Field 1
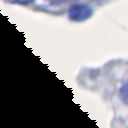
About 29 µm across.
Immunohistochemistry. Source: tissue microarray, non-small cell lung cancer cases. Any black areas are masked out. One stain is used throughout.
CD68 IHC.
The field consists mainly of alveolar tissue.
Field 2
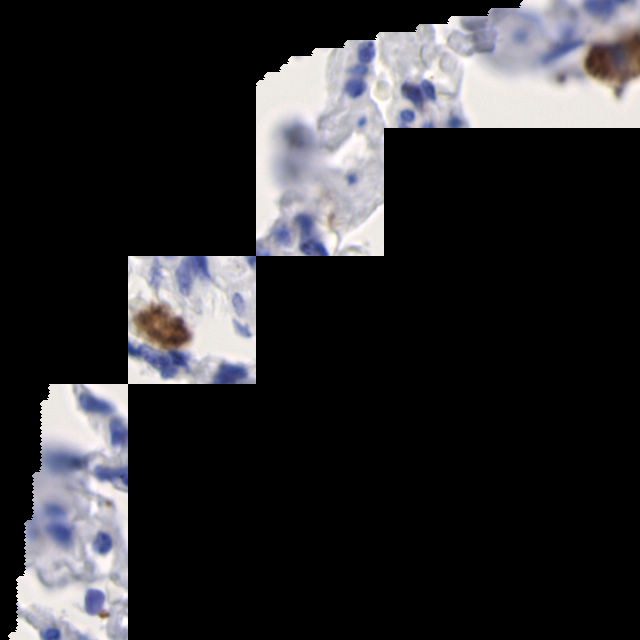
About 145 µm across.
The region was marked as alveolar tissue.
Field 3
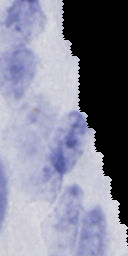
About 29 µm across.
This field shows tumor.